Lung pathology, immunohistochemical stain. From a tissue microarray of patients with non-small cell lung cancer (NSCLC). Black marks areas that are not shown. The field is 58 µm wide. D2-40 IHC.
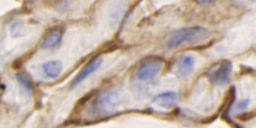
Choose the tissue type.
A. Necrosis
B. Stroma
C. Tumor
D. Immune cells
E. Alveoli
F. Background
E. Alveoli